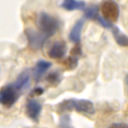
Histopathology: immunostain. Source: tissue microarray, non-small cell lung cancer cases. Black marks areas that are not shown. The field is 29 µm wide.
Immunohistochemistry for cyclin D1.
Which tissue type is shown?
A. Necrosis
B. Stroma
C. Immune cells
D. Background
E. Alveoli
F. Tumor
E. Alveoli